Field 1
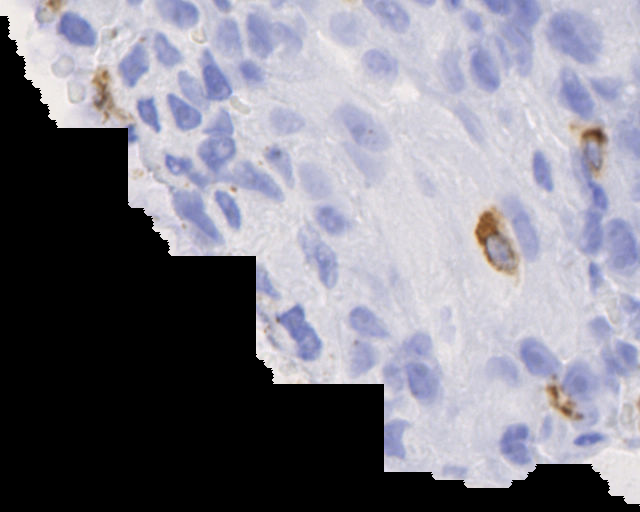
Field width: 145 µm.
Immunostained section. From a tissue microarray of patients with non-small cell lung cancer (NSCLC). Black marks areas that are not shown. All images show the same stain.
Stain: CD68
Tissue: tumor
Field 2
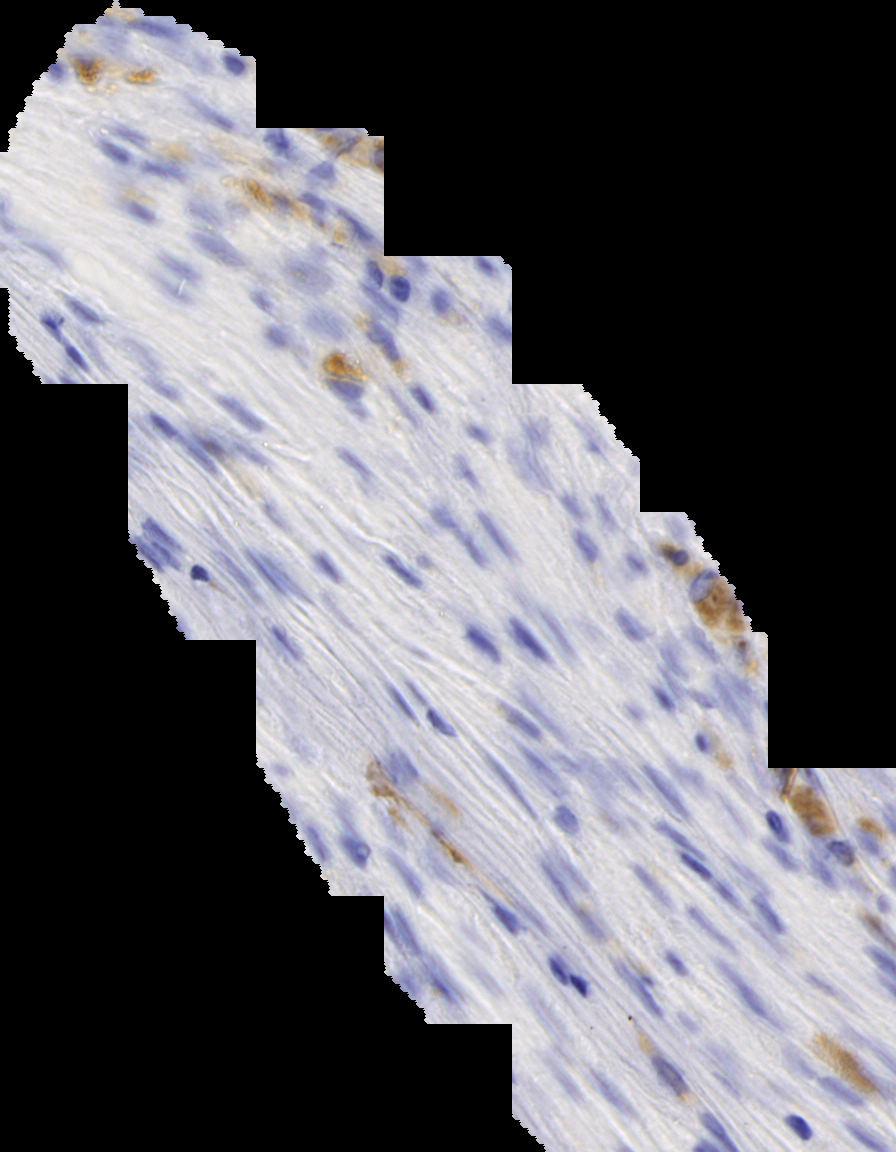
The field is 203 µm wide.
Tissue: stroma
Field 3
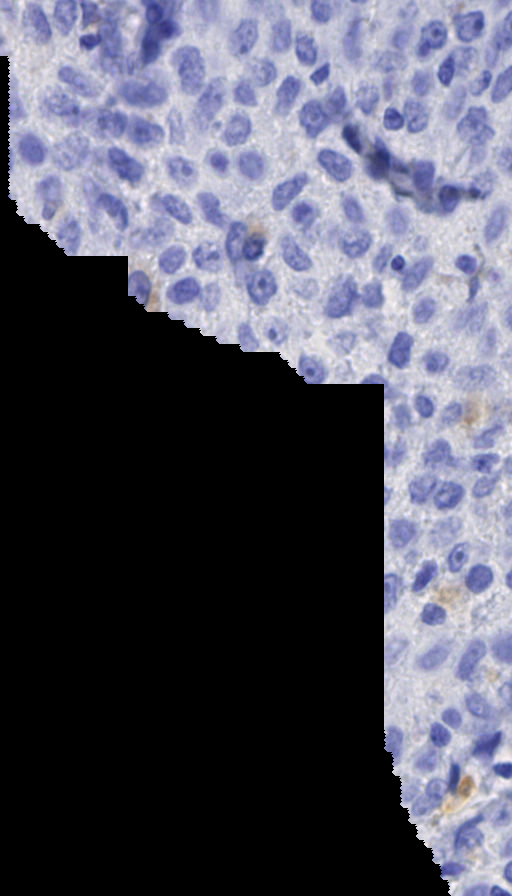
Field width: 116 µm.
Tissue: tumor